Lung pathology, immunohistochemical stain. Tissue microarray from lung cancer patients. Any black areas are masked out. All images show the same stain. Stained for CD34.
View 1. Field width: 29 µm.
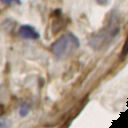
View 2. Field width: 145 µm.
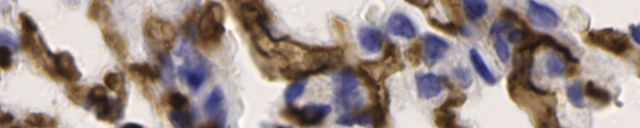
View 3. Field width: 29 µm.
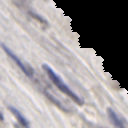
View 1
Tissue: stroma
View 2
Tissue: alveoli
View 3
Tissue: stroma